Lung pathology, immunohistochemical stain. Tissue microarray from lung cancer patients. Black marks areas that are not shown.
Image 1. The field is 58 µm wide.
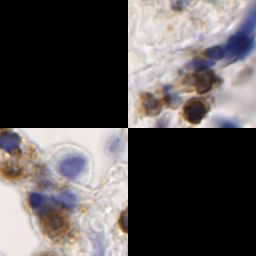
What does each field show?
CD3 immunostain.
Alveoli.
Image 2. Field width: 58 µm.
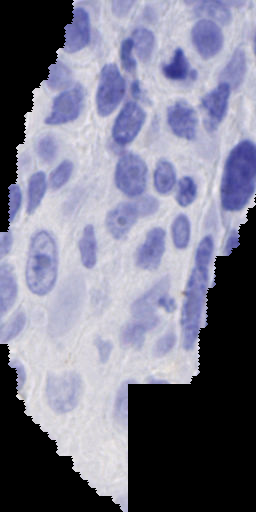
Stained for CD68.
Tumor cells.